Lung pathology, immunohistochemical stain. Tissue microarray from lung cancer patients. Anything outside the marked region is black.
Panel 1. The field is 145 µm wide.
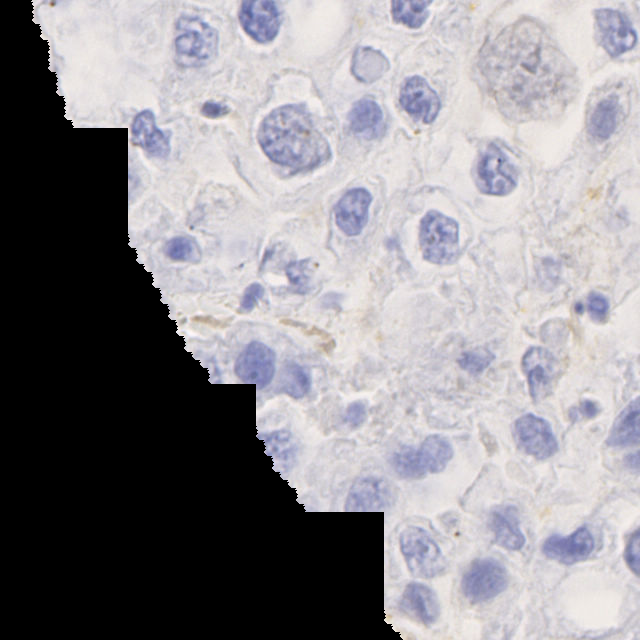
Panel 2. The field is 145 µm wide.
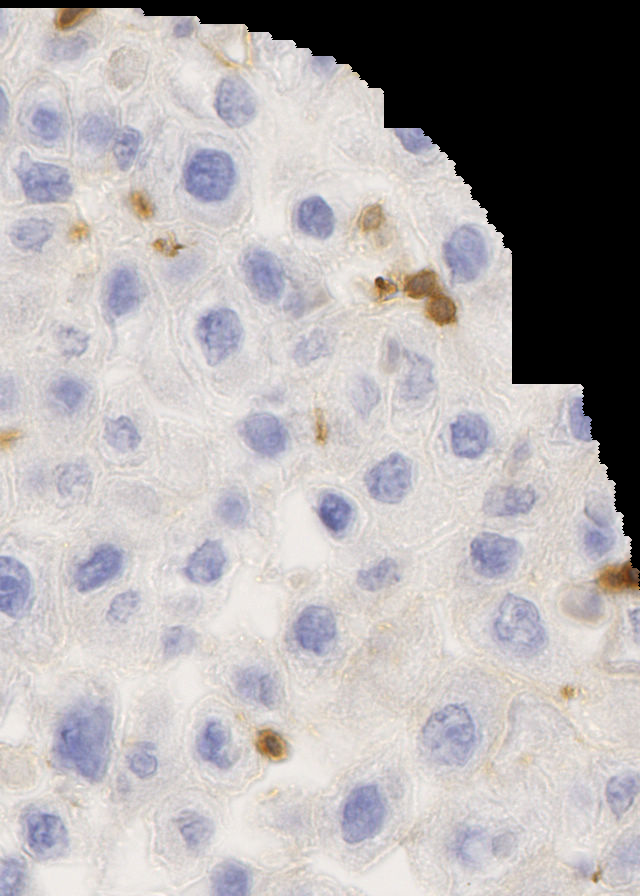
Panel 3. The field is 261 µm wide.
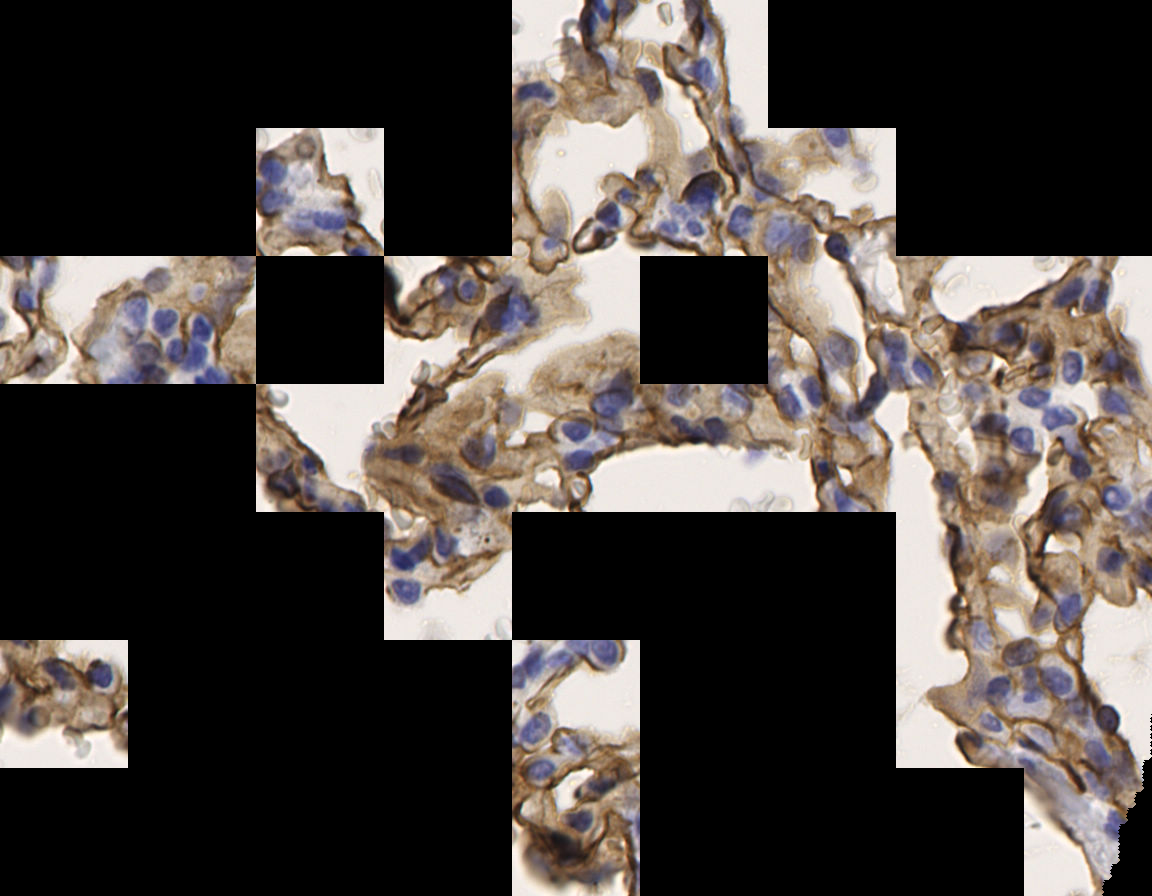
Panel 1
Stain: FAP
Tissue: tumor
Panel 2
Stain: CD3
Tissue: tumor
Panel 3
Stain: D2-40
Tissue: alveoli